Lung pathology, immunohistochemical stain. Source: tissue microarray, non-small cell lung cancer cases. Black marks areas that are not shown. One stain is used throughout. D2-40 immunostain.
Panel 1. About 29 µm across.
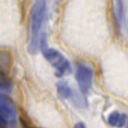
Tissue type: alveolar tissue.
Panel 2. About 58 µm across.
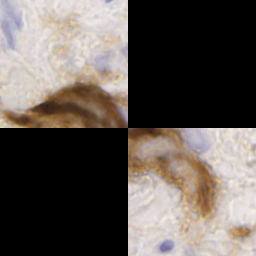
Alveolar tissue.